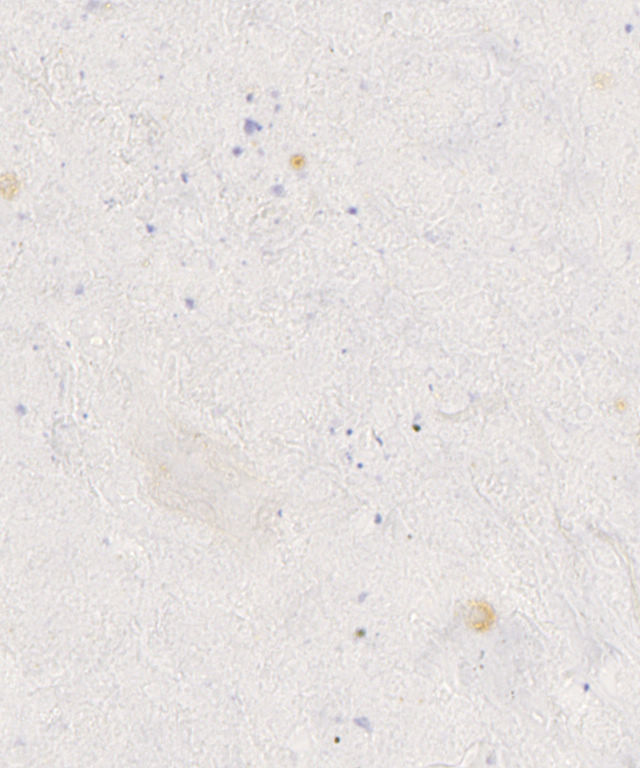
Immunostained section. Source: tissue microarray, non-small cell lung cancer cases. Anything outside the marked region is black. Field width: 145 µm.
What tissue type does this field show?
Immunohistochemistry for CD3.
Necrotic tissue.